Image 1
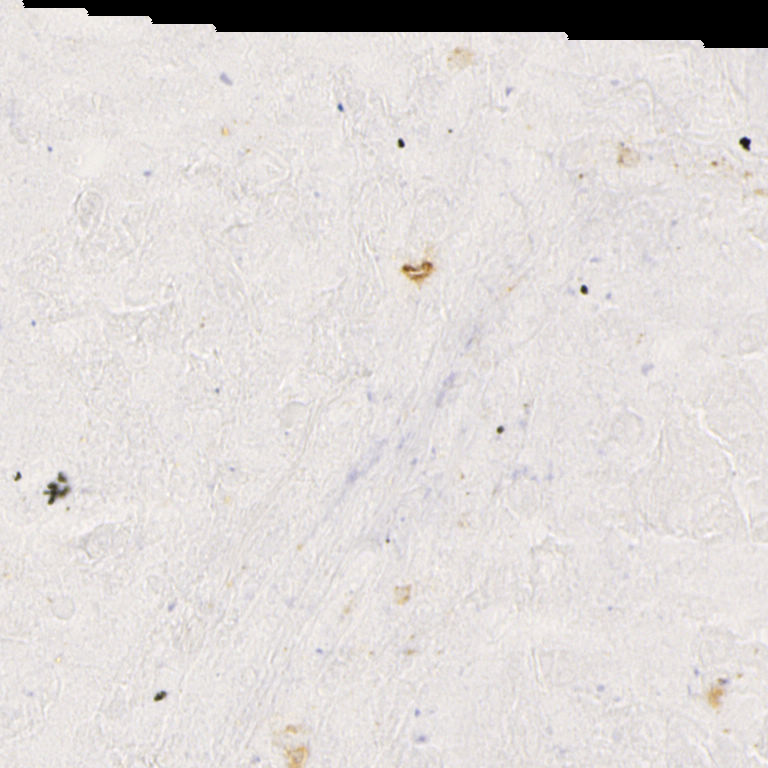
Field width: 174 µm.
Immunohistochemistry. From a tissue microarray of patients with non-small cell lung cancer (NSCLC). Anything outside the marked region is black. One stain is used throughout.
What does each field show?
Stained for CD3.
Necrotic tissue.
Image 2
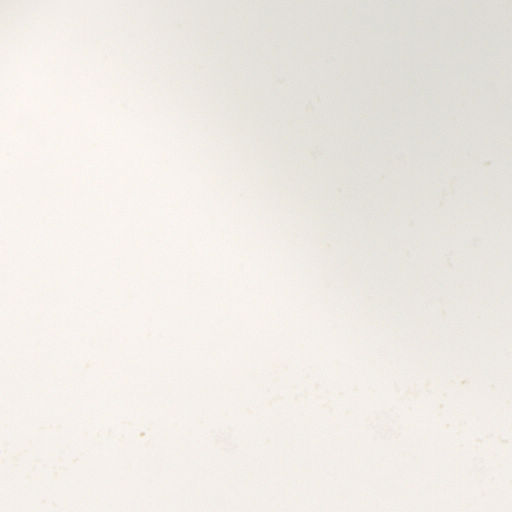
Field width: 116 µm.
Background.
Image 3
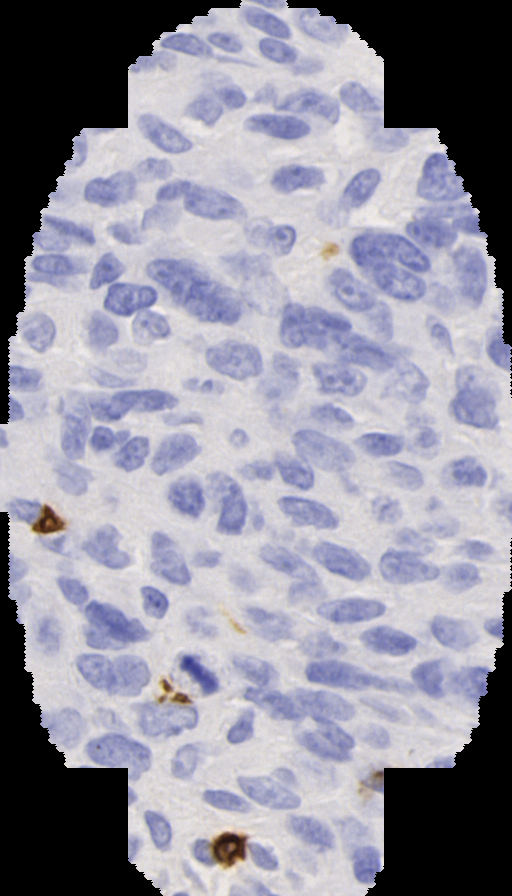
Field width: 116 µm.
Tumor cells.